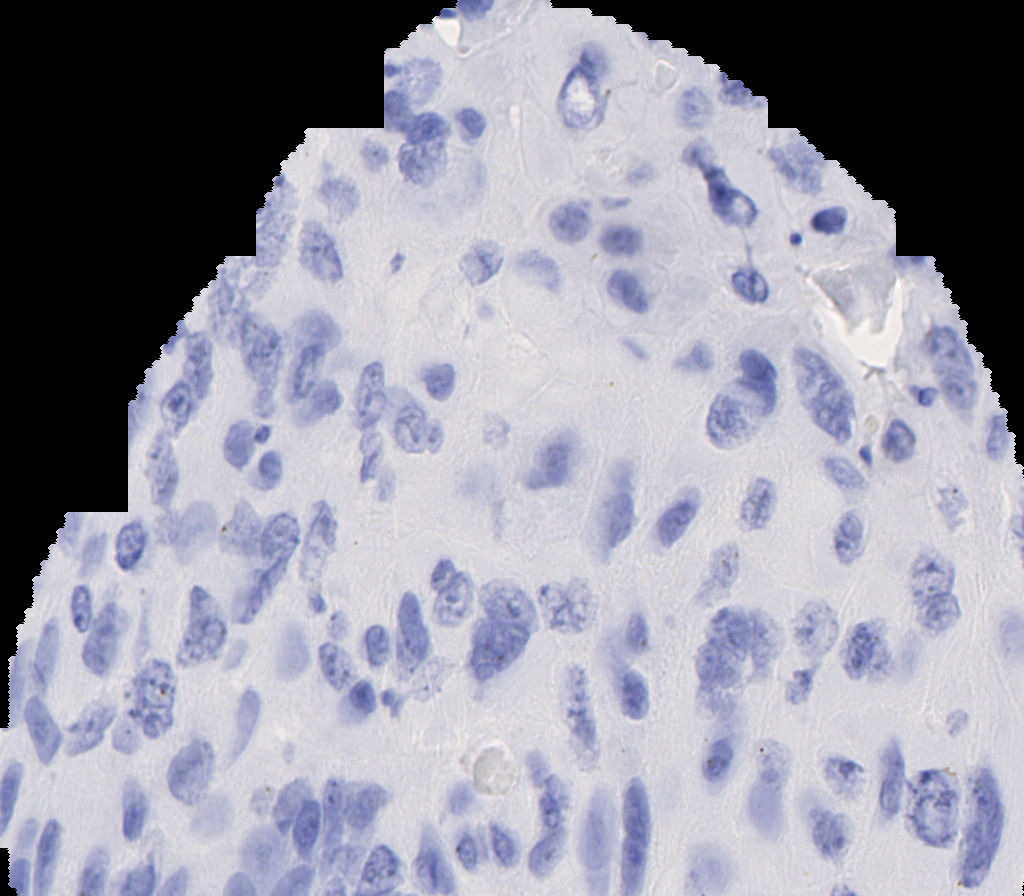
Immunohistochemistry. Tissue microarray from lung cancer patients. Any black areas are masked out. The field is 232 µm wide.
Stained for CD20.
The region was marked as tumor tissue.